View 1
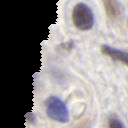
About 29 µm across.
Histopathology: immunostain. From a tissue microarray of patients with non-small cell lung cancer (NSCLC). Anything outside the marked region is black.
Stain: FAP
Tissue: alveoli
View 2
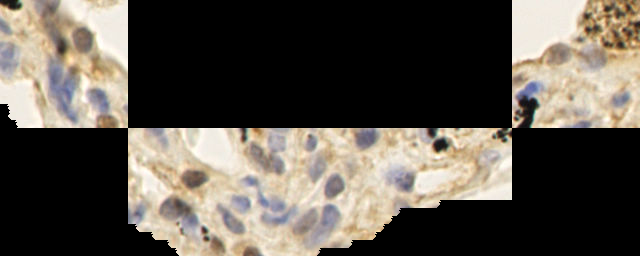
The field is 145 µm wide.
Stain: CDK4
Tissue: alveoli
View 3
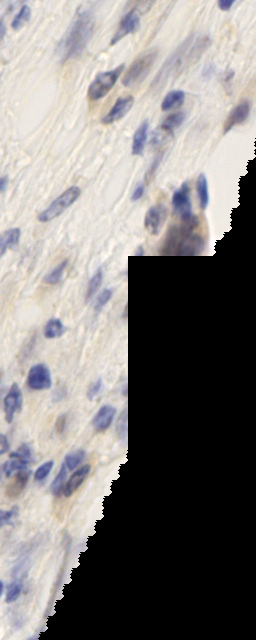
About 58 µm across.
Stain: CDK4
Tissue: stroma
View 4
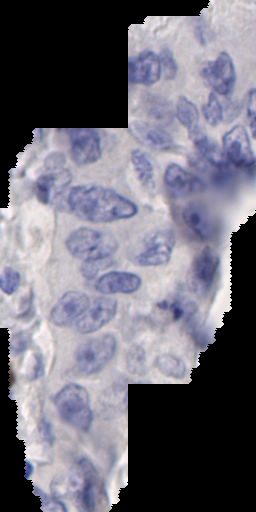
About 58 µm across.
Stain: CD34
Tissue: tumor